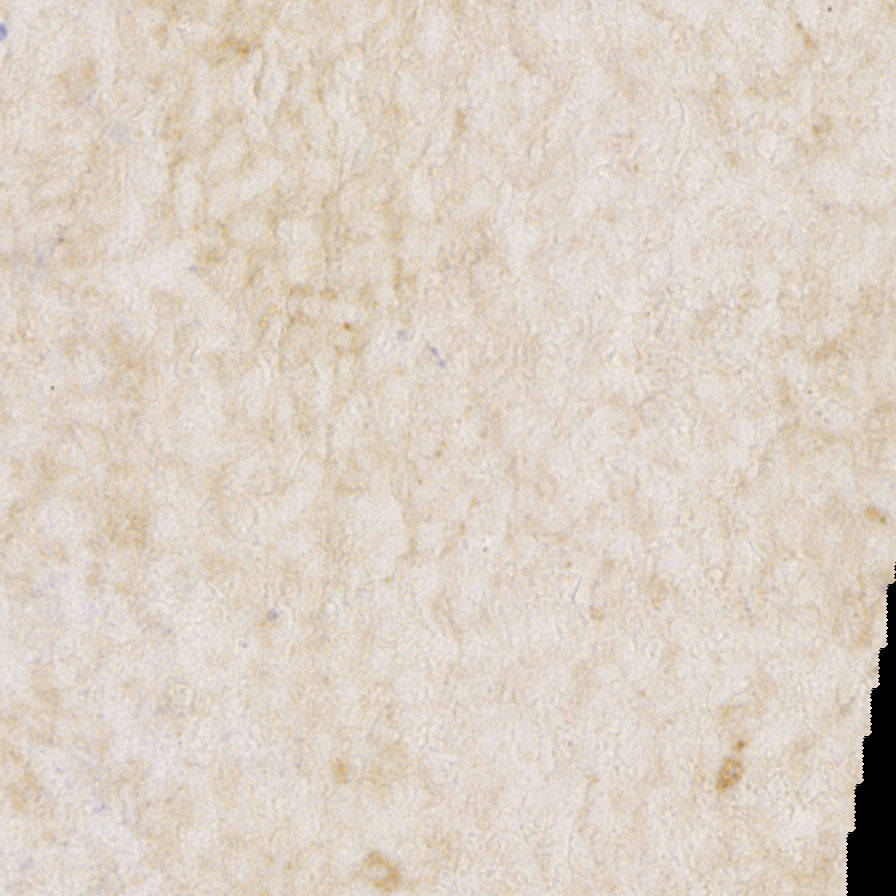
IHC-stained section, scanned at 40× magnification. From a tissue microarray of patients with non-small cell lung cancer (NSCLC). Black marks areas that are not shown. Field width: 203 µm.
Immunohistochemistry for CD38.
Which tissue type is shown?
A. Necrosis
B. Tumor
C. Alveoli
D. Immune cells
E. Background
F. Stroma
A. Necrosis